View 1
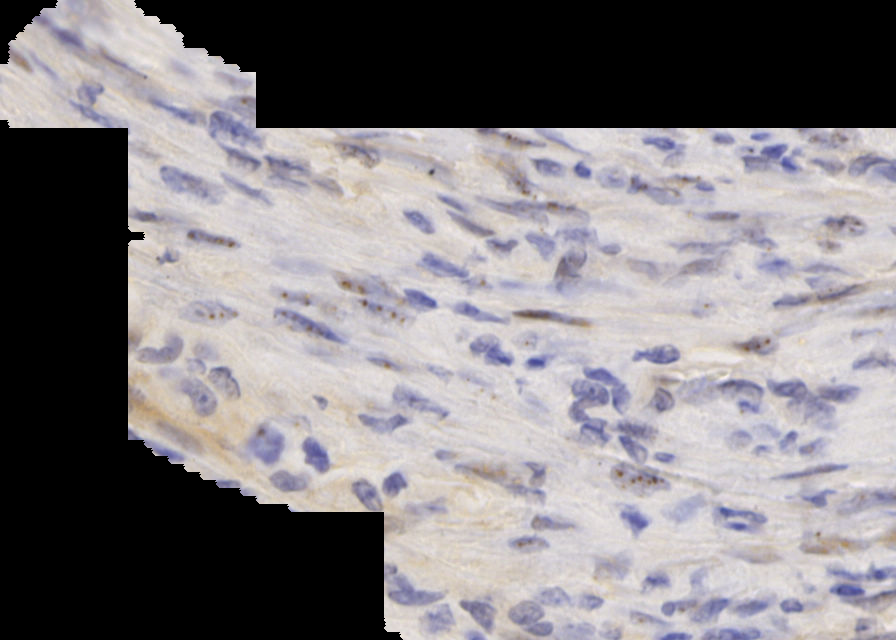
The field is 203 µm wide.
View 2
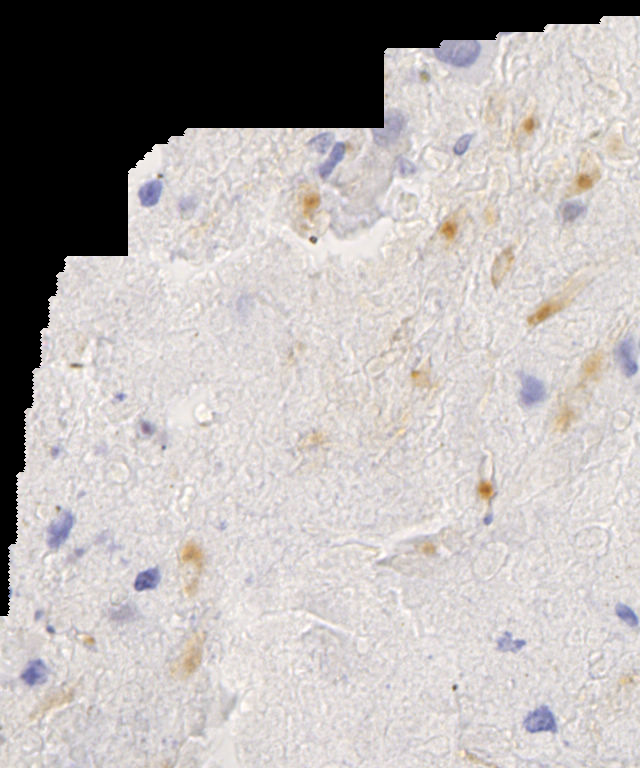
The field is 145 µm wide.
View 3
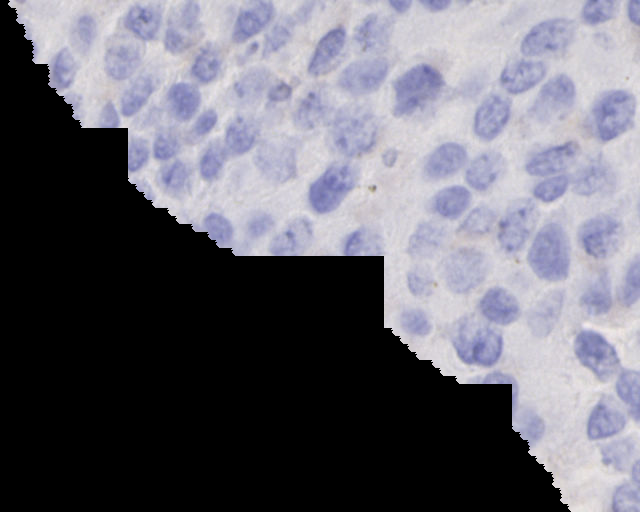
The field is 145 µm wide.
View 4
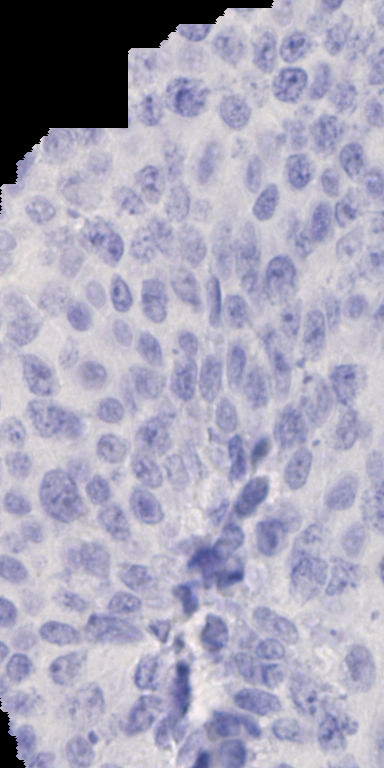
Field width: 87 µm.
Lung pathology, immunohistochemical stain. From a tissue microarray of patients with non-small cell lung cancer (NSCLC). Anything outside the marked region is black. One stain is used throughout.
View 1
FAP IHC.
Tissue type: stroma.
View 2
Necrotic tissue.
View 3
The region was marked as tumor cells.
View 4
Tumor cells.